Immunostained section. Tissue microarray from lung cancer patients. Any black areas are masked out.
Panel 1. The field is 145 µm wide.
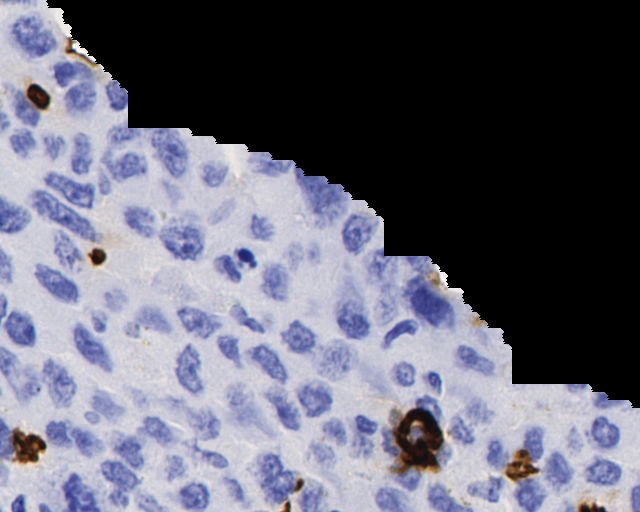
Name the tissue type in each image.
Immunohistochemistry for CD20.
Tumor cells.
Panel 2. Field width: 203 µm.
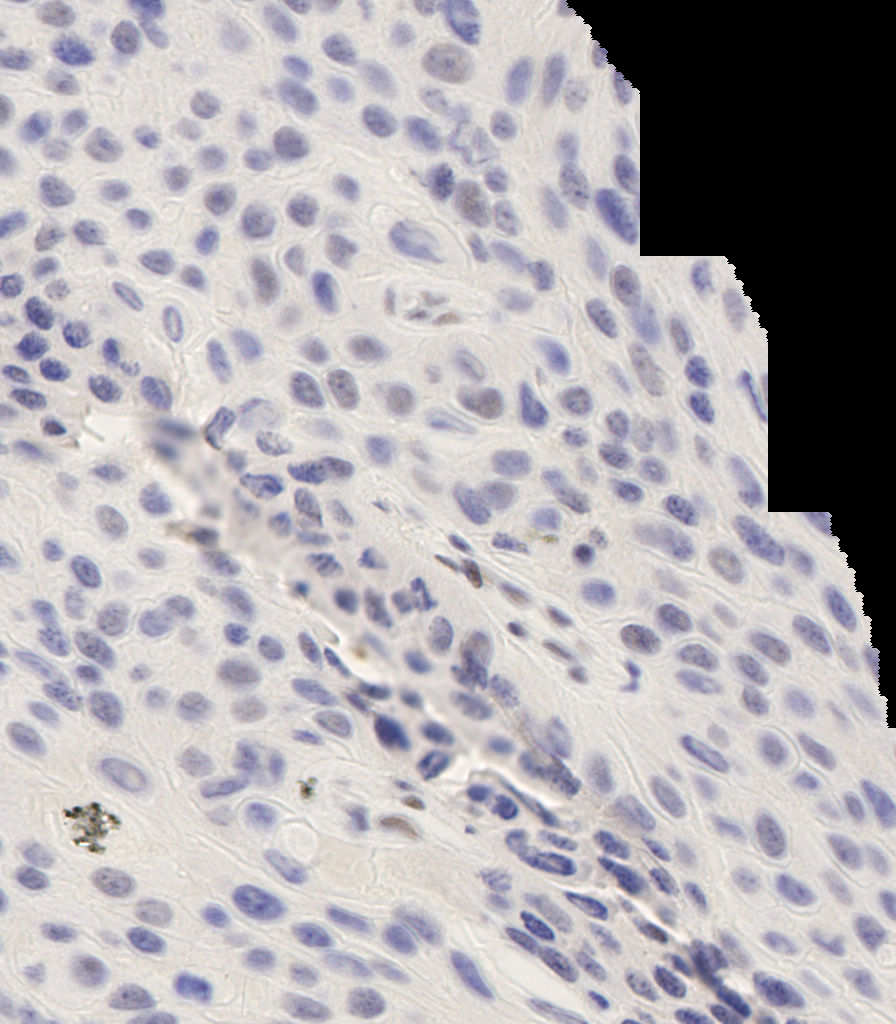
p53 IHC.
Tumor cells.
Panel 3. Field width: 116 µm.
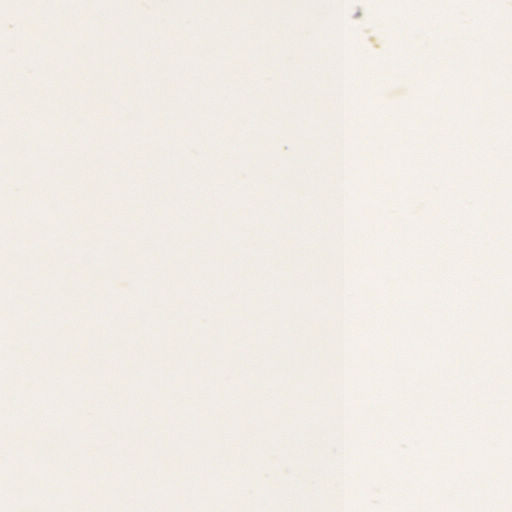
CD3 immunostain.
Background.
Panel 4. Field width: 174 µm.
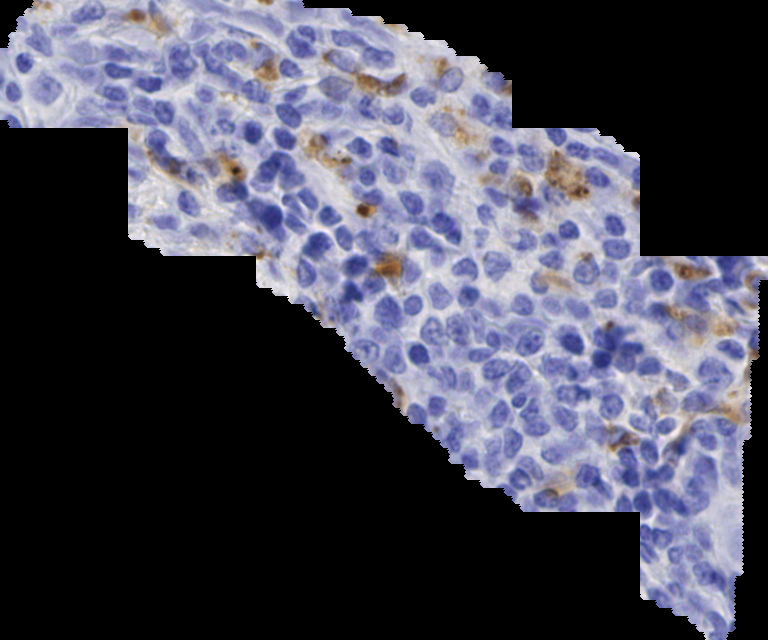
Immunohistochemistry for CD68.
Immune cells.